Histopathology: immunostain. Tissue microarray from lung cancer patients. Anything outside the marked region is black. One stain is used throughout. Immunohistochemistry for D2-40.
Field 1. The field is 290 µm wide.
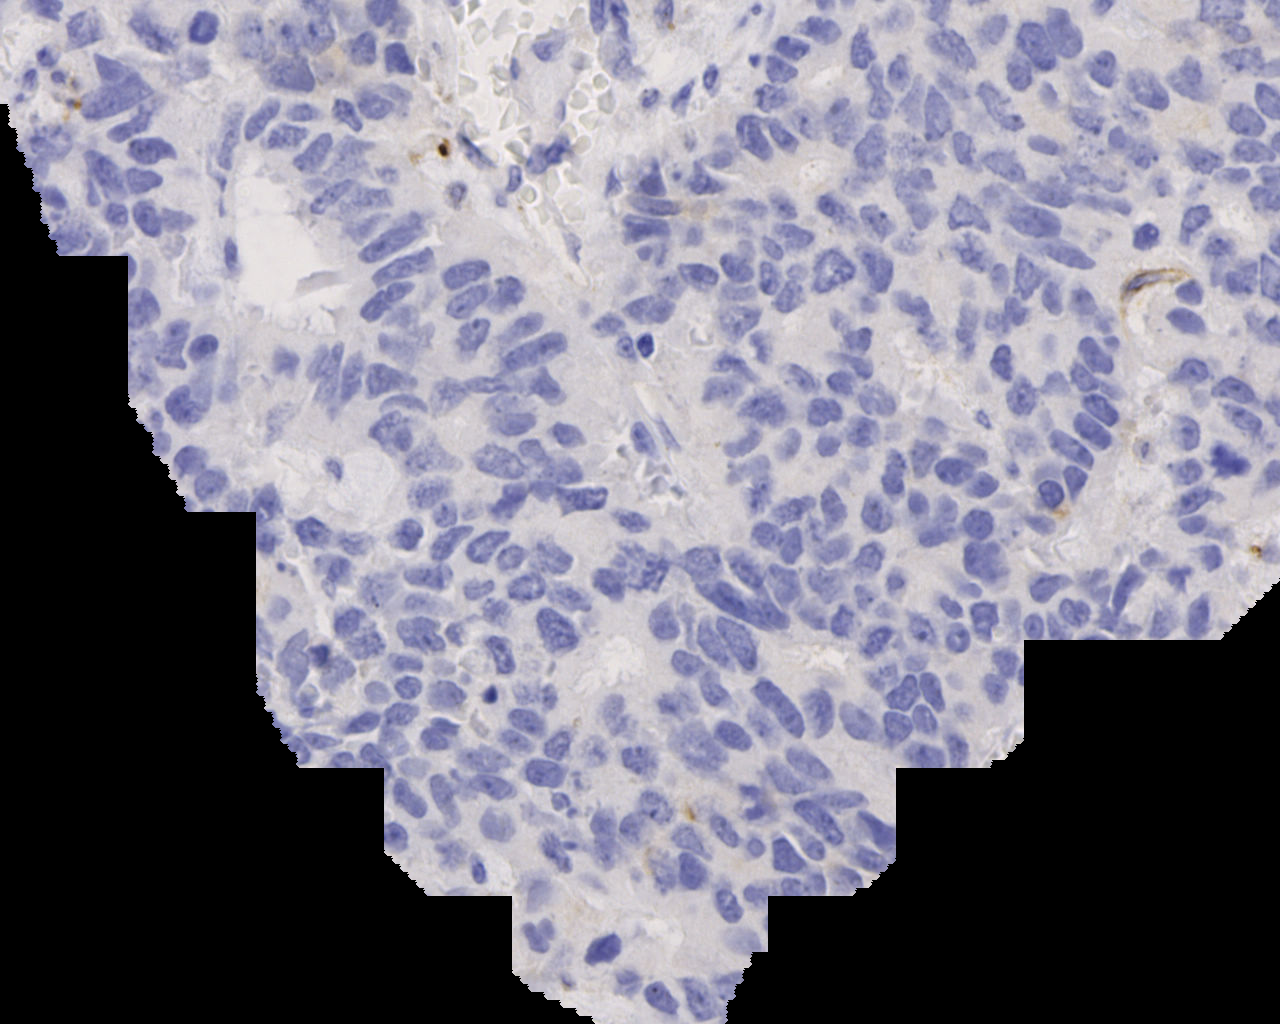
{"tissue": "tumor"}
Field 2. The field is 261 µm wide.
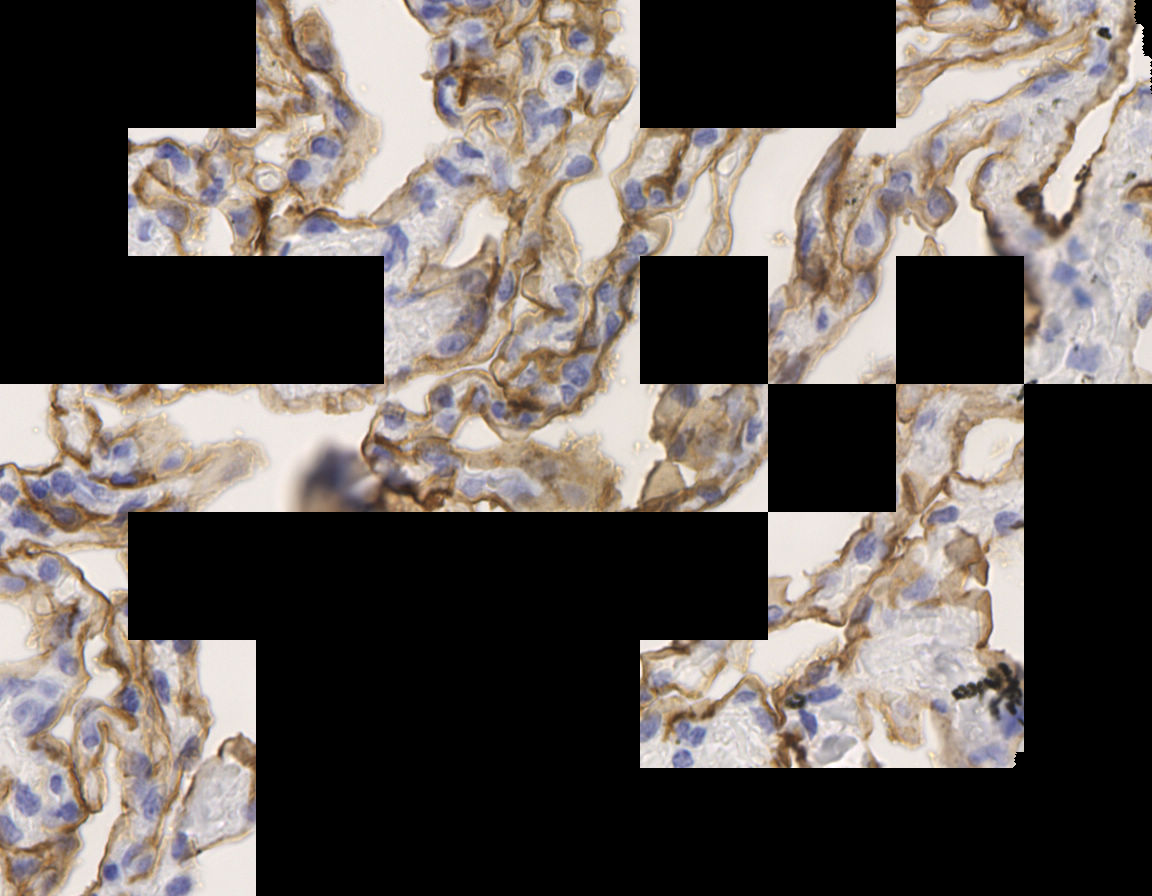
{"tissue": "alveoli"}